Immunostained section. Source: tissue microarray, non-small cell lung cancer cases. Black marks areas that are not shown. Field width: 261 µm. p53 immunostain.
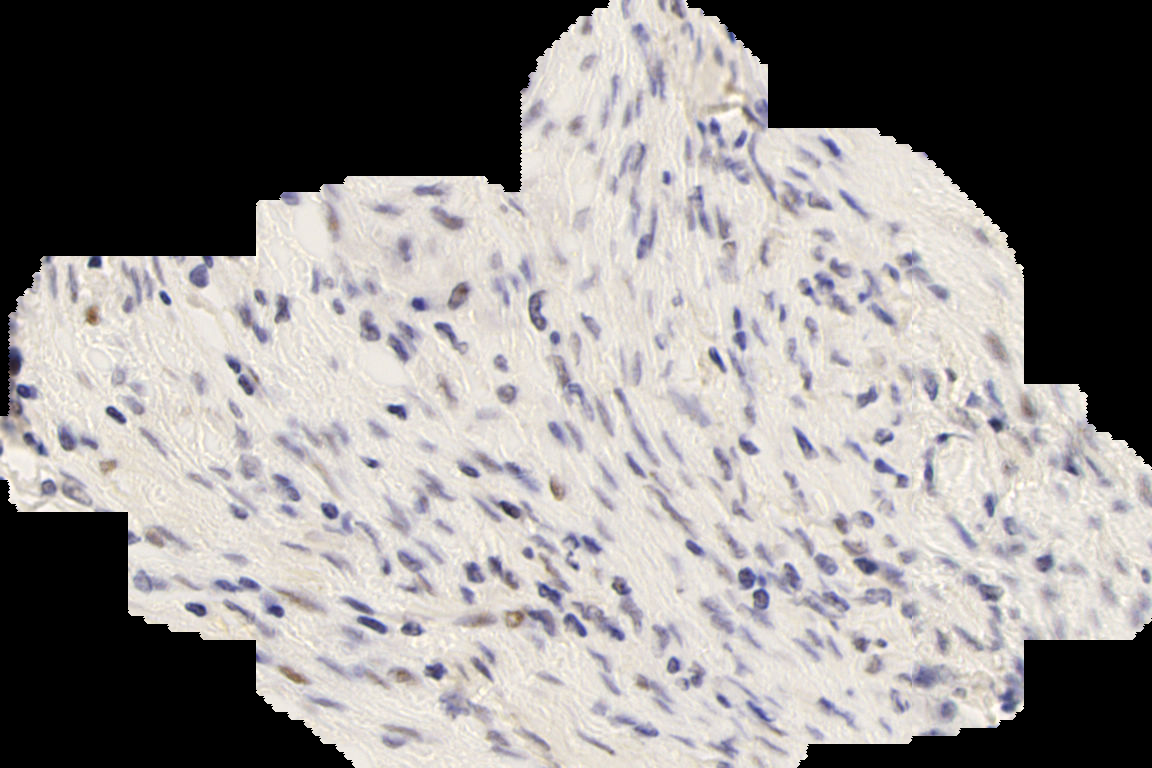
Tissue: stroma